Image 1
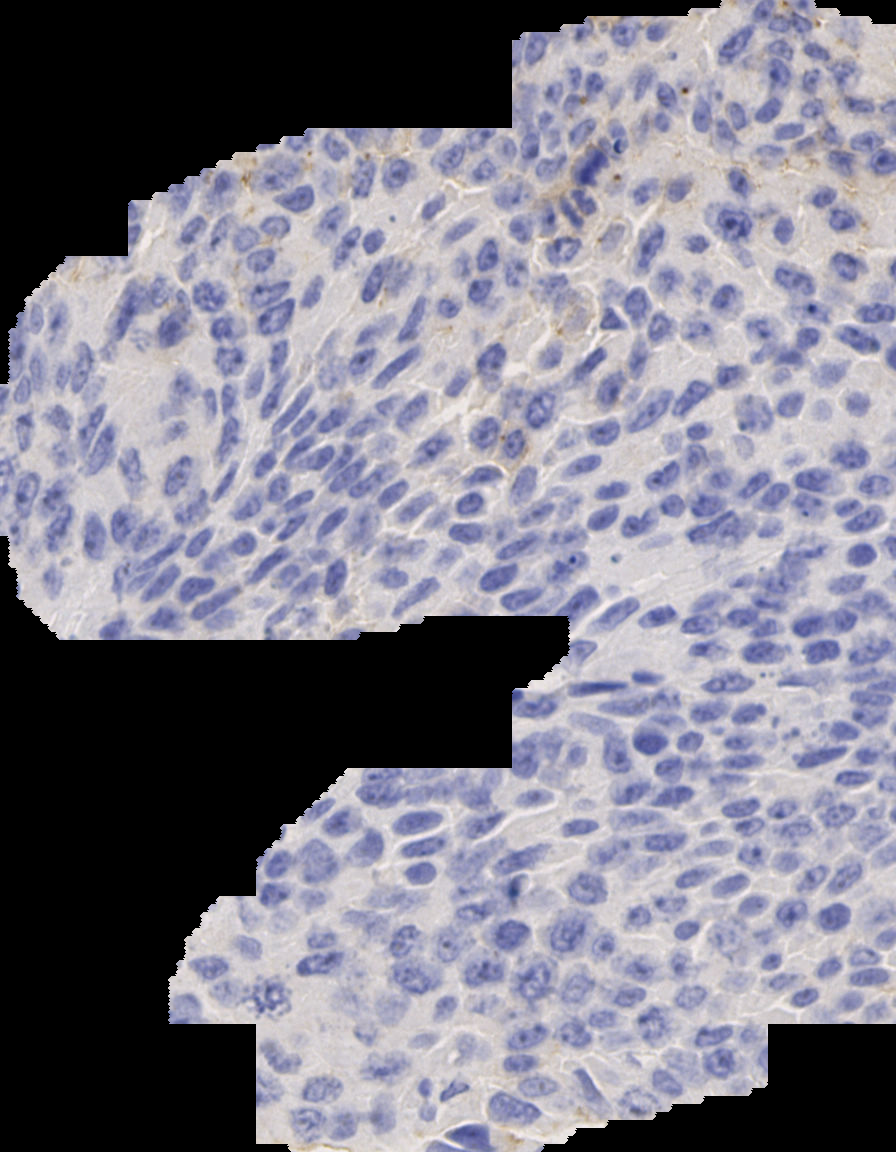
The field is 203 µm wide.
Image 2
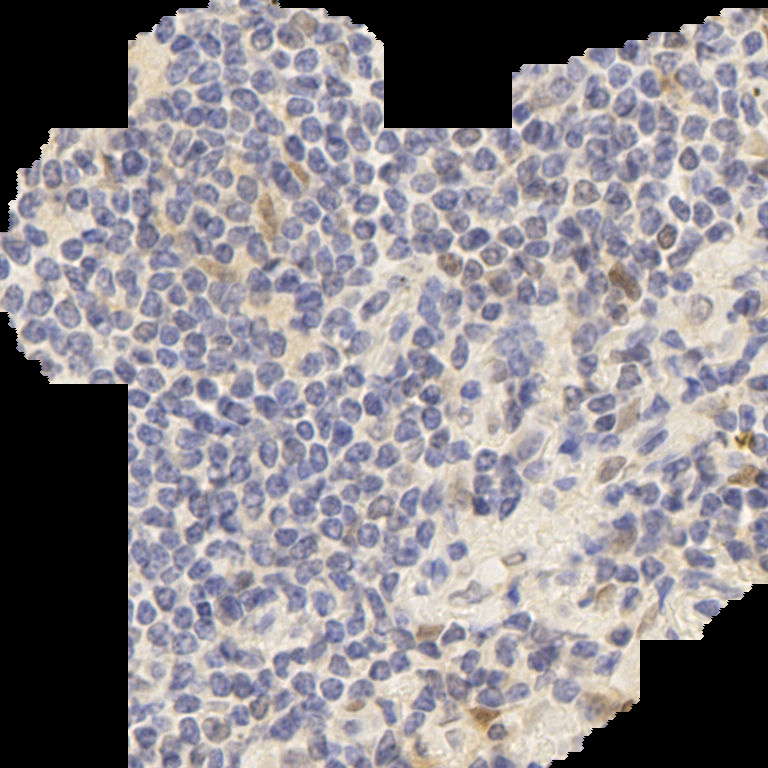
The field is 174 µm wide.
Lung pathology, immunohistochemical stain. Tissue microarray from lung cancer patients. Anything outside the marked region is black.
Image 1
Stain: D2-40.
The field consists mainly of tumor.
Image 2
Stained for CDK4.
Tissue type: immune cells.